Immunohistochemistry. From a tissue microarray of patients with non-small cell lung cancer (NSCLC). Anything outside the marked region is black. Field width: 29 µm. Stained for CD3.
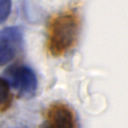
Tissue: alveoli